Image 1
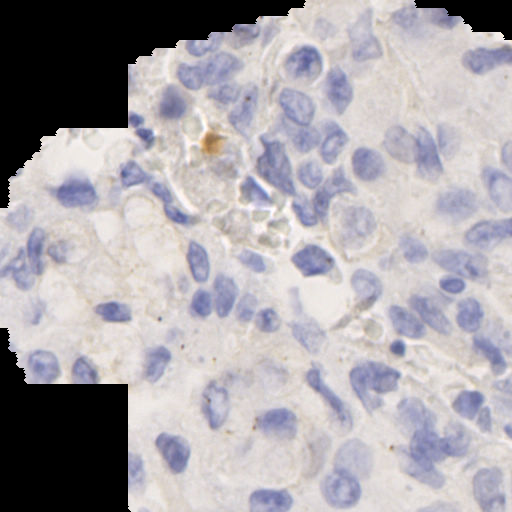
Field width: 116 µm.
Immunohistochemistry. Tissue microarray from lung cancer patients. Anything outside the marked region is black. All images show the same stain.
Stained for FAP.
This field shows tumor tissue.
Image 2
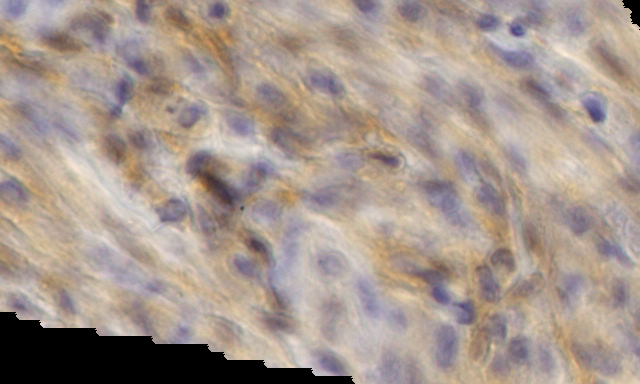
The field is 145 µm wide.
Stromal tissue.
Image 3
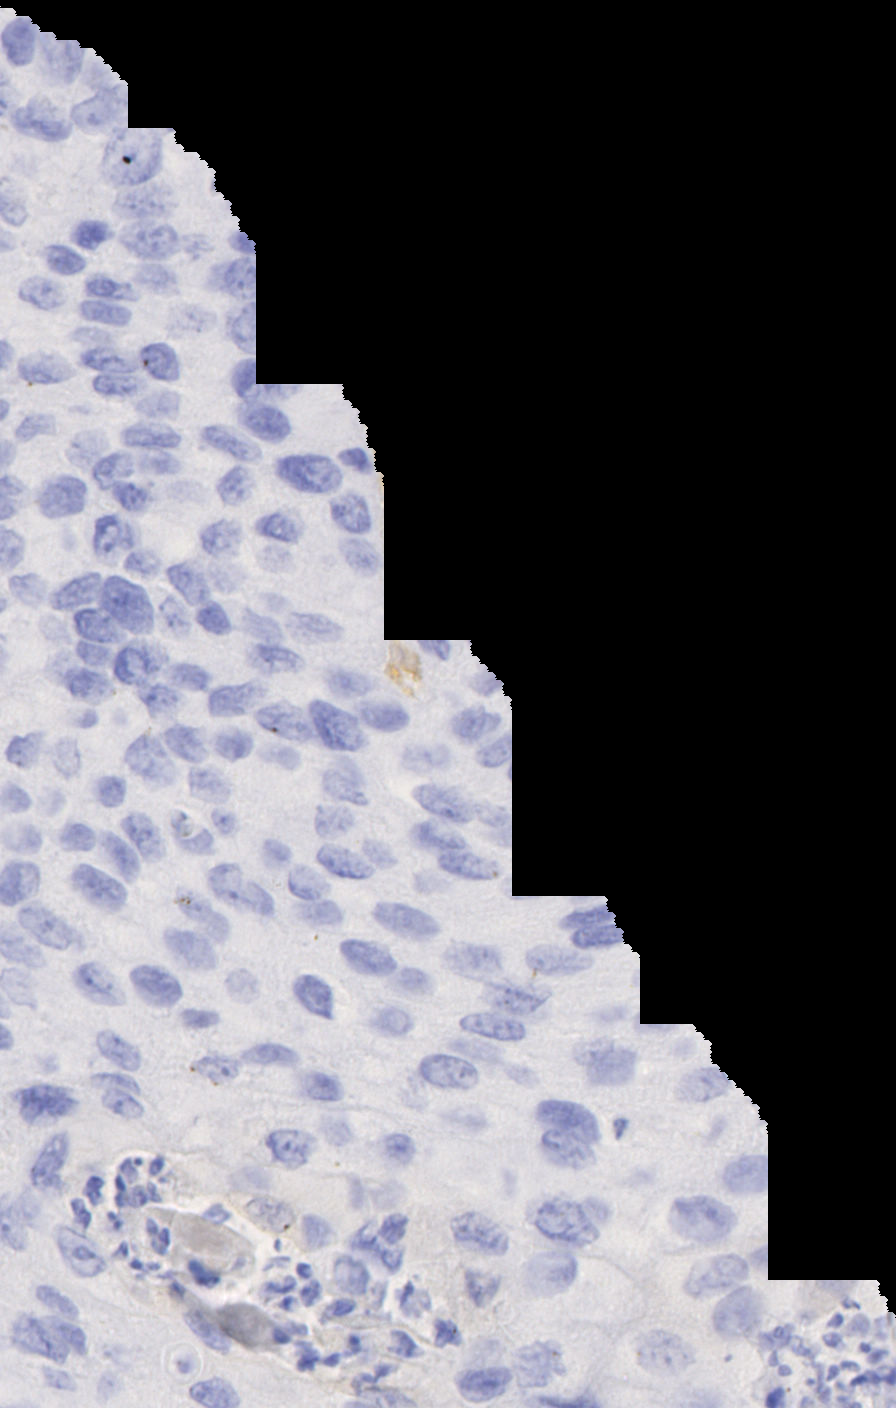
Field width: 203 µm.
This field shows tumor tissue.
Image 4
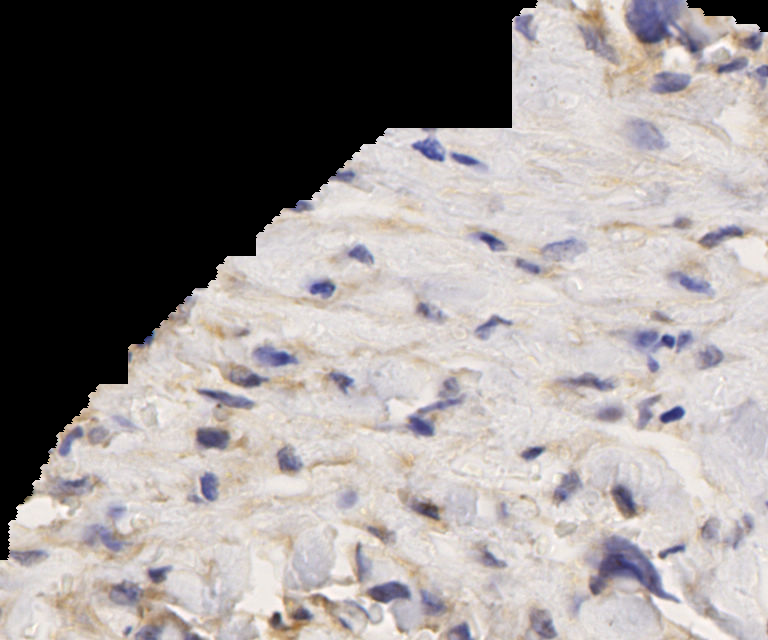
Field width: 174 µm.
Tissue type: stromal tissue.